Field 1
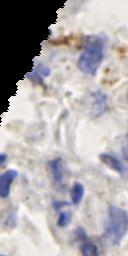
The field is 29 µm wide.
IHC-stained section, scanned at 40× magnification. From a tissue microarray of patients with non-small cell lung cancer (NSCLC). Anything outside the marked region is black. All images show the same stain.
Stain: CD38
Tissue: alveoli
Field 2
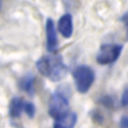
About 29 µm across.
Tissue: alveoli